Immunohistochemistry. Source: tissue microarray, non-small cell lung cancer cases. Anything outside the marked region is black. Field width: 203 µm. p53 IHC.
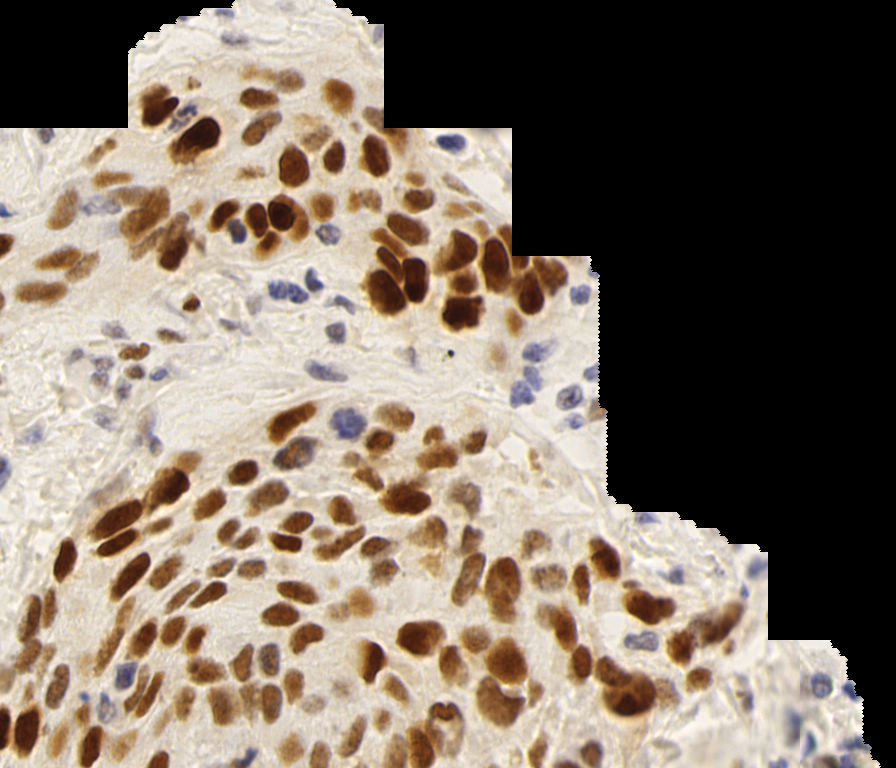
This field shows tumor cells.